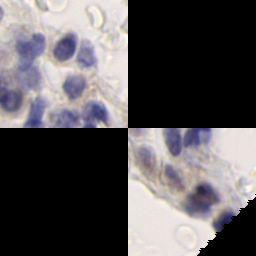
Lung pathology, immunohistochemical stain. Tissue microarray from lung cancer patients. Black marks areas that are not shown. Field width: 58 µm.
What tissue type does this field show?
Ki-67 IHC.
Alveolar tissue.